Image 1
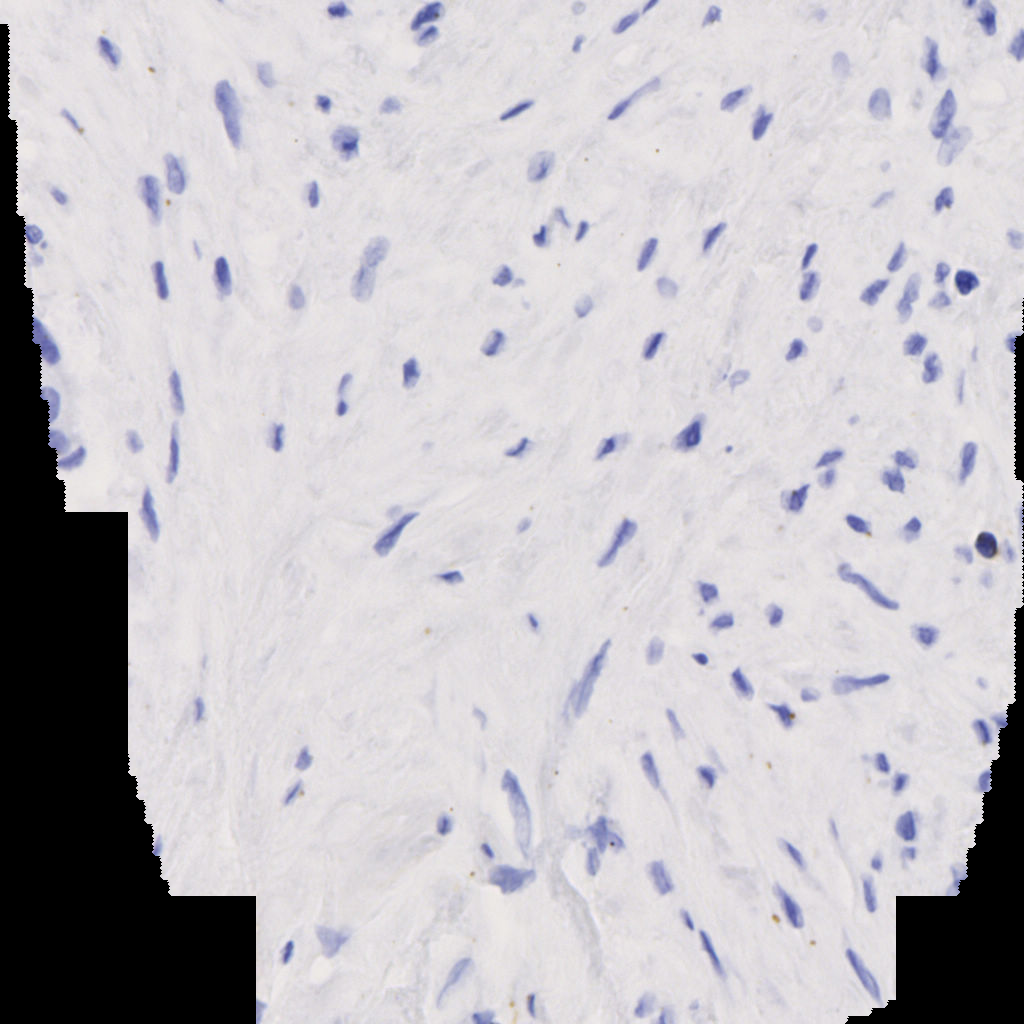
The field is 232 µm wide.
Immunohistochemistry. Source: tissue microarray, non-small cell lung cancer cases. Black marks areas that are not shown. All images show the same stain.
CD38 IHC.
Tissue type: stromal tissue.
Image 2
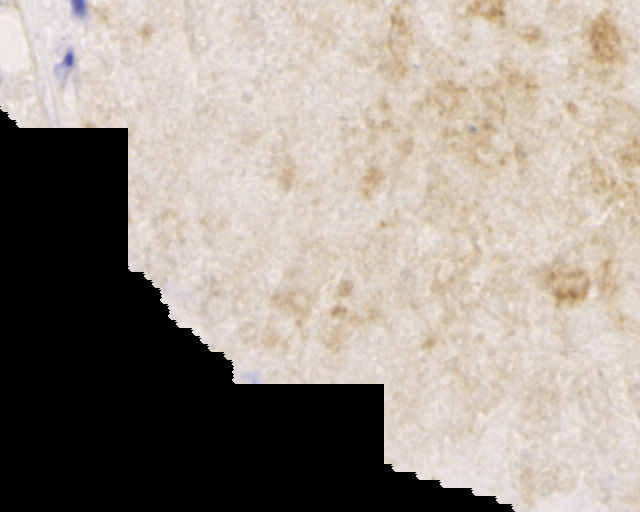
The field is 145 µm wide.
Tissue type: necrotic tissue.